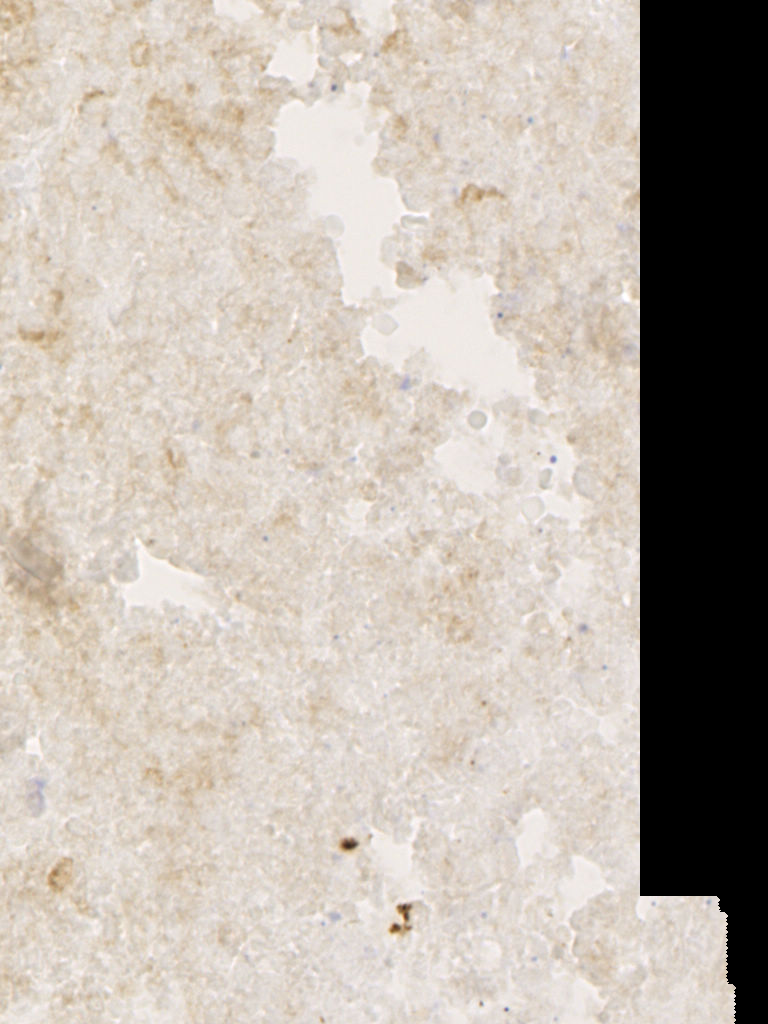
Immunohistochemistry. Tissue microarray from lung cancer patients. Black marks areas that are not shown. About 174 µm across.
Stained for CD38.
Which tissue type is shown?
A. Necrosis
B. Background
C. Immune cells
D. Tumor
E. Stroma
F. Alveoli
A. Necrosis